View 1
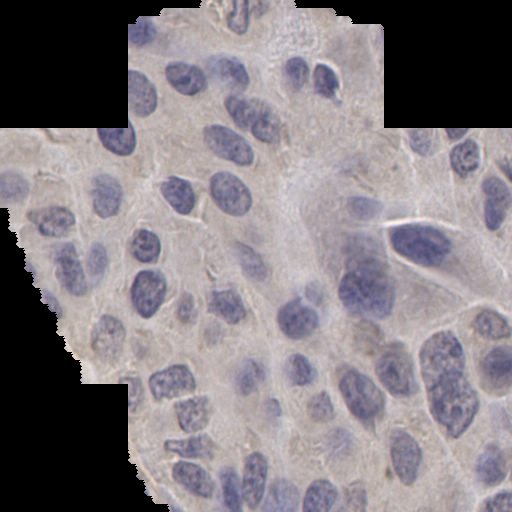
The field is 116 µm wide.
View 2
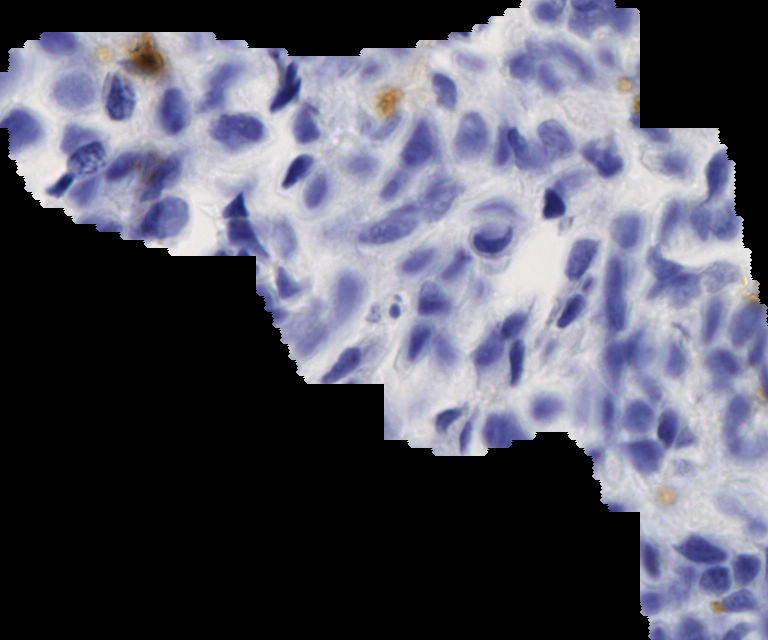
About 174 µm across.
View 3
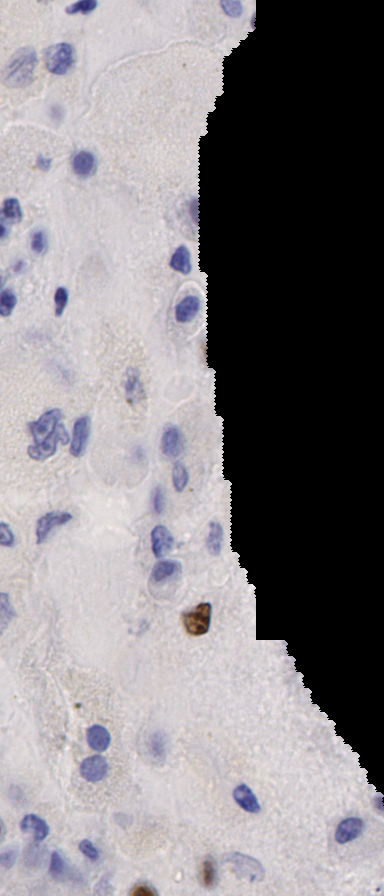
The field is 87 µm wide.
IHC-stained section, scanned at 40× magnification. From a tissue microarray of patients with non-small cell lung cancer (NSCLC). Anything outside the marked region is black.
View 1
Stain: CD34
Tissue: tumor
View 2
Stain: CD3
Tissue: tumor
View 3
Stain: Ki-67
Tissue: stroma